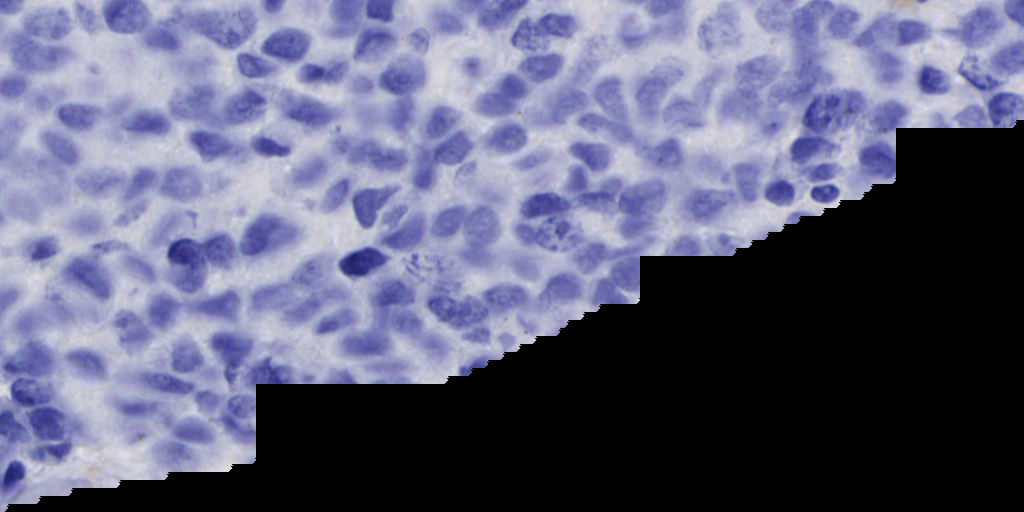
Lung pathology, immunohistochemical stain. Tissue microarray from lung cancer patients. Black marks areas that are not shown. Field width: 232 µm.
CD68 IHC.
The field consists mainly of tumor tissue.